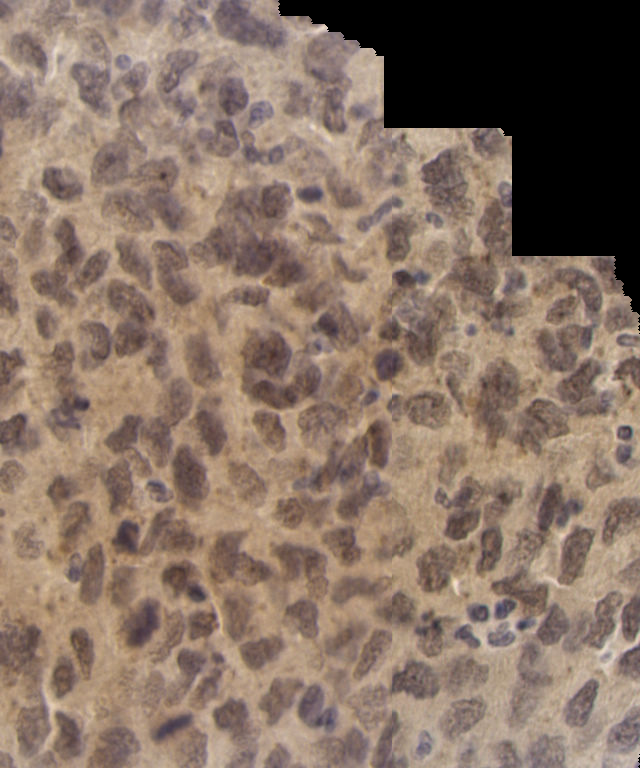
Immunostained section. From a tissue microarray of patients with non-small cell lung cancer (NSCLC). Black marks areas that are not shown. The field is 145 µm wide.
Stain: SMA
Tissue: tumor